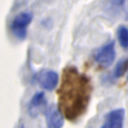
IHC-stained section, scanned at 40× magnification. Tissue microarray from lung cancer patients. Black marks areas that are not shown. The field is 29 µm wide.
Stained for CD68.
{"tissue": "alveoli"}